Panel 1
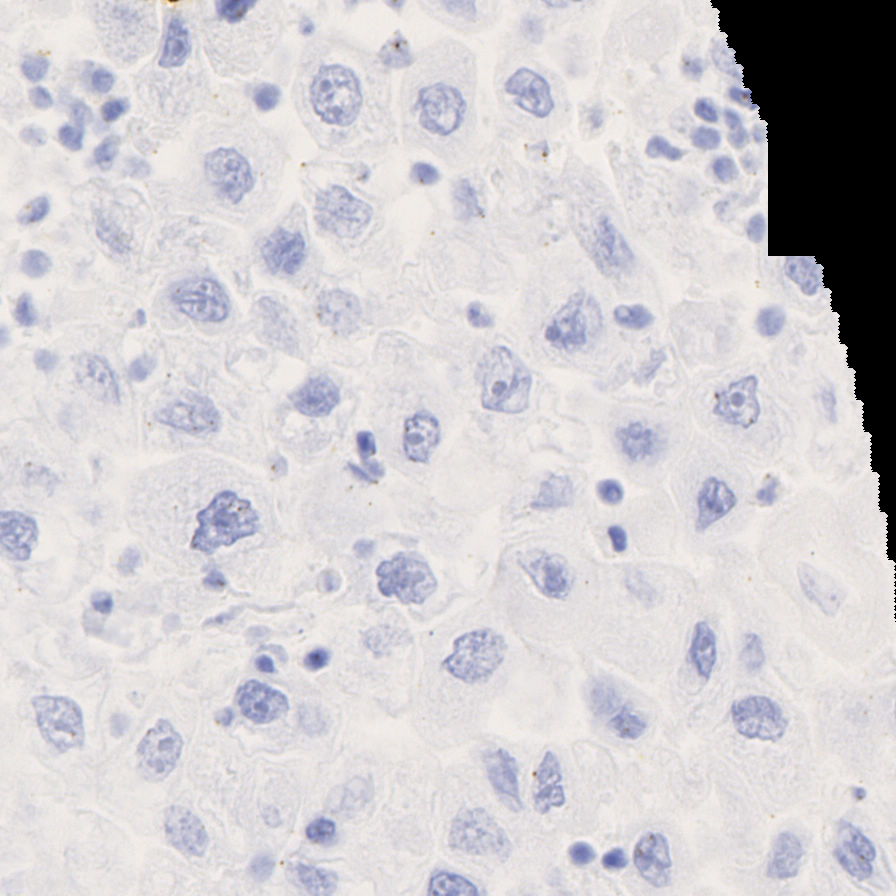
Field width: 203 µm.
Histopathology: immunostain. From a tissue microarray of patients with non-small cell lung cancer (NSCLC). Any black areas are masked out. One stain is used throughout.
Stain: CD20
Tissue: tumor
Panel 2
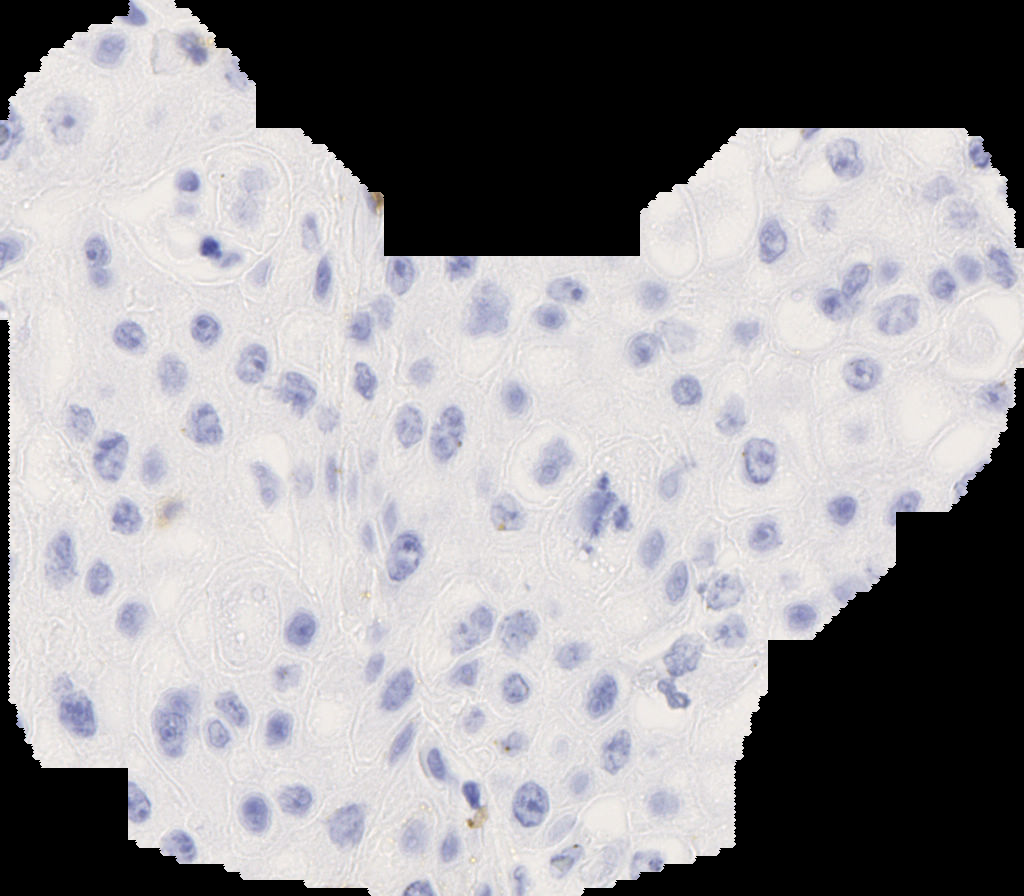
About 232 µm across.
Tissue: tumor